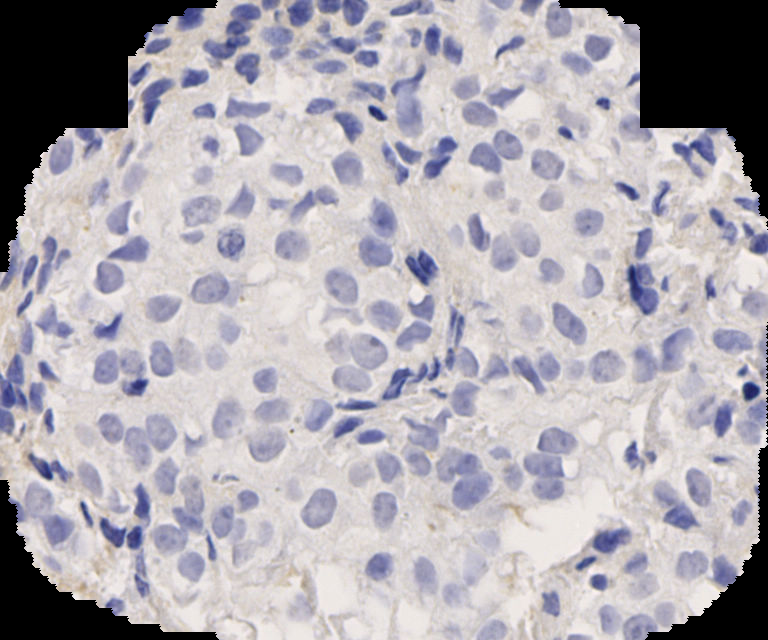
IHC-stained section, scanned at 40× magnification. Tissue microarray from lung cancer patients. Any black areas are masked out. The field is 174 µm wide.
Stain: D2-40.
Predominantly tumor cells.